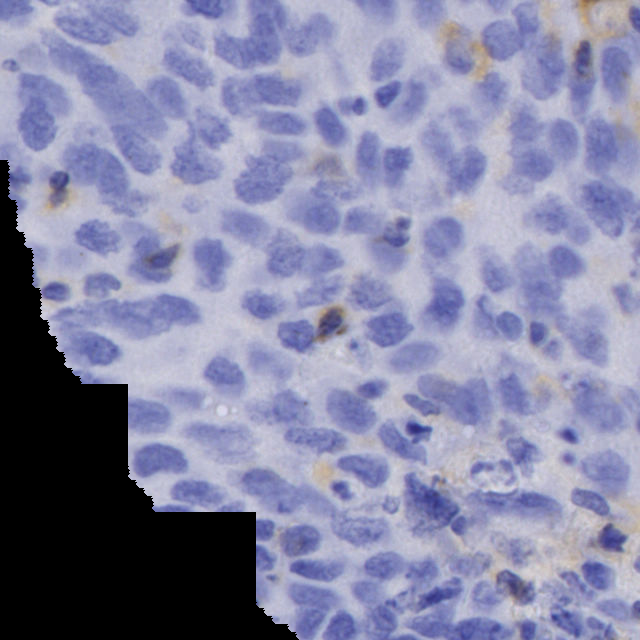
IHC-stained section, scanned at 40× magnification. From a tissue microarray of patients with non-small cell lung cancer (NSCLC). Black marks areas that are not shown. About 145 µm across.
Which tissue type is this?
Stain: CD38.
Tumor tissue.